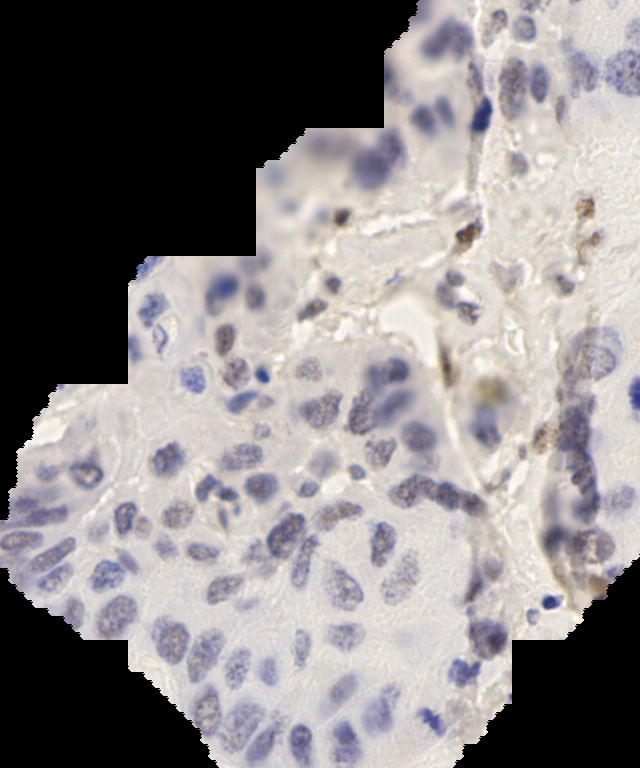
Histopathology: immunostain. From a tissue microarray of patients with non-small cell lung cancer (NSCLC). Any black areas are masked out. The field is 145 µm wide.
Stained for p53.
Tumor cells.